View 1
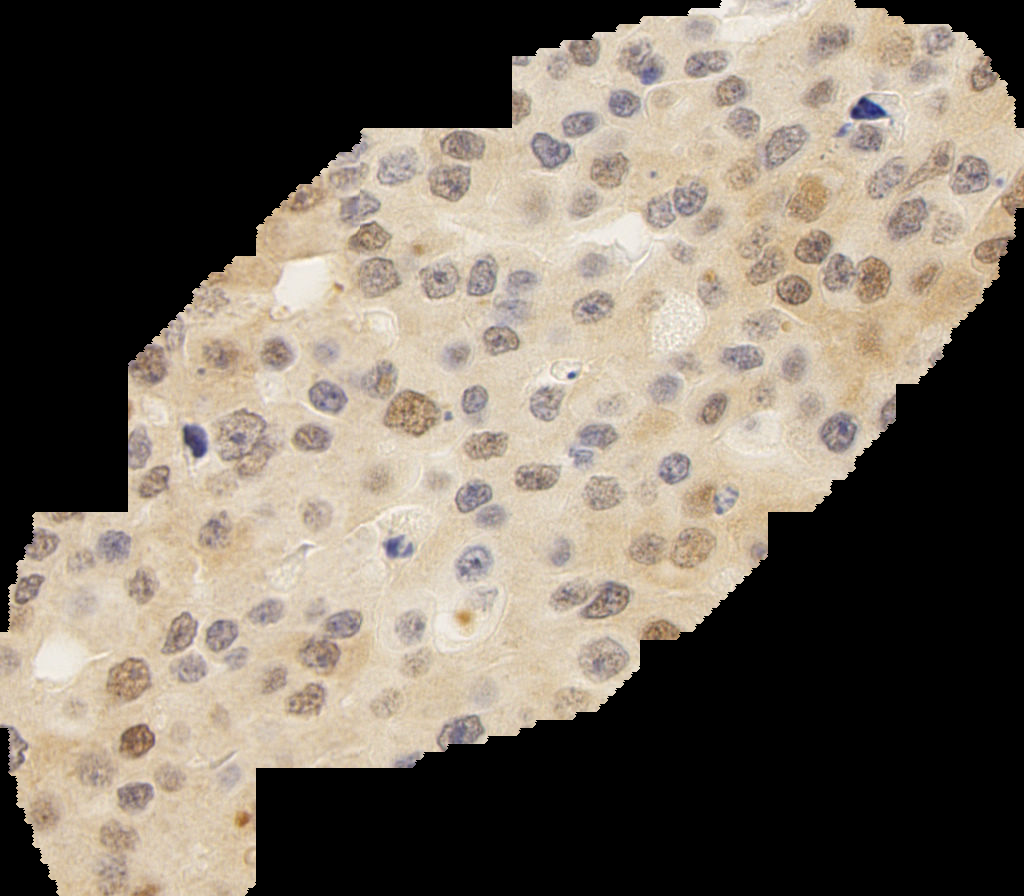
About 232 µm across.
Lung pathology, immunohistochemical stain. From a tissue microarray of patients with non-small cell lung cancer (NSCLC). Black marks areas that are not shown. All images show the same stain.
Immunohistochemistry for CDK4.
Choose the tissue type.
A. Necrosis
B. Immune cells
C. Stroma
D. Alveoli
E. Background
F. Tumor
F. Tumor
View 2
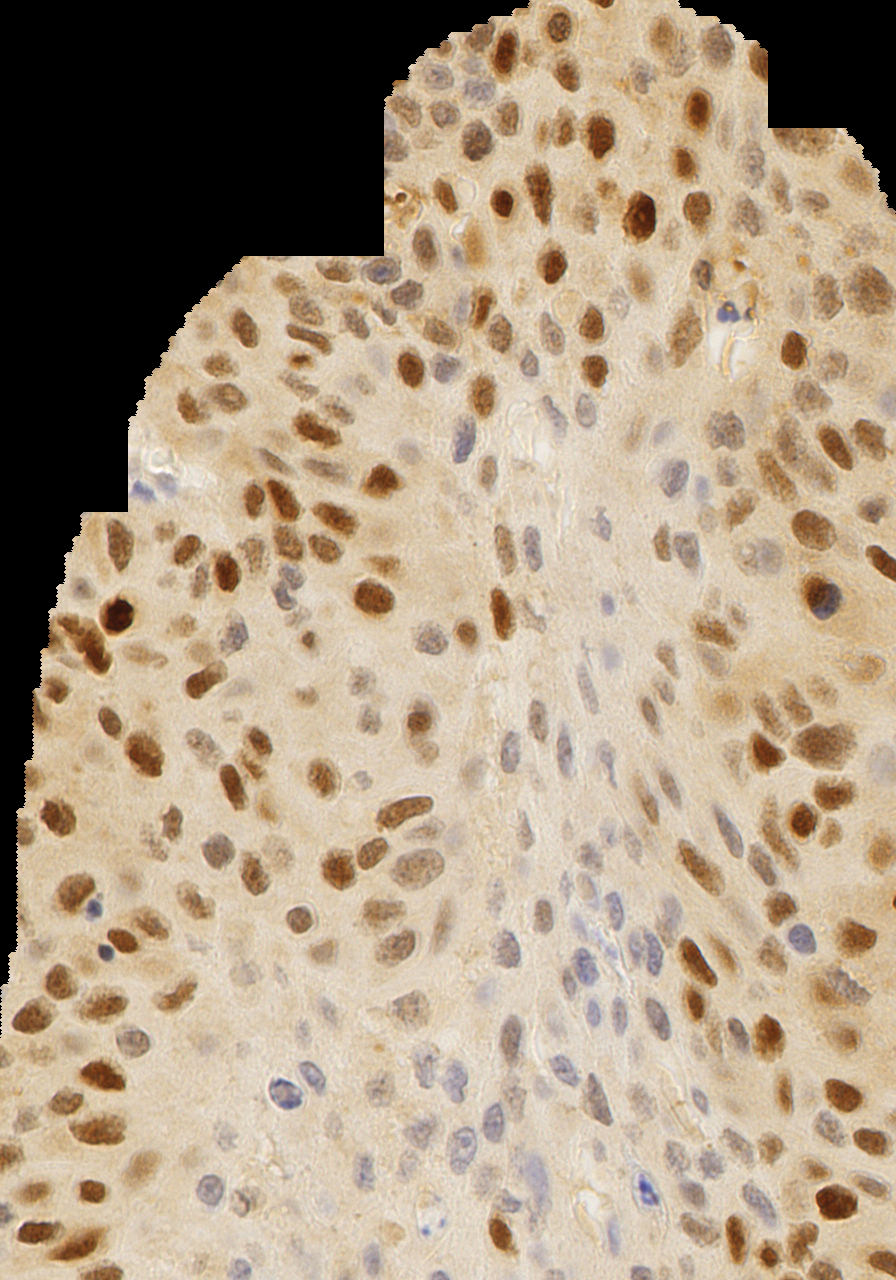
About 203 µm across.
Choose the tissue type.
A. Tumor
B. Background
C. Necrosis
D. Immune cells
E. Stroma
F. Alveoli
A. Tumor